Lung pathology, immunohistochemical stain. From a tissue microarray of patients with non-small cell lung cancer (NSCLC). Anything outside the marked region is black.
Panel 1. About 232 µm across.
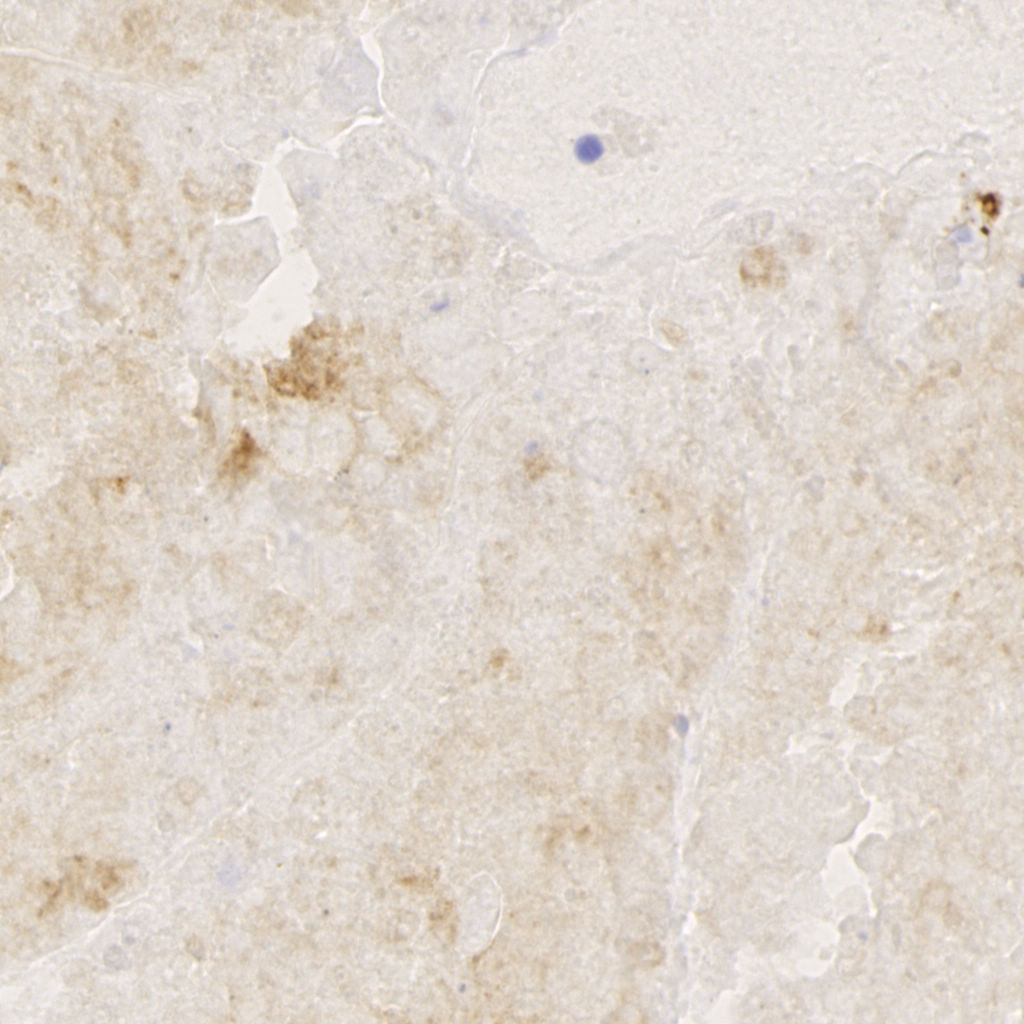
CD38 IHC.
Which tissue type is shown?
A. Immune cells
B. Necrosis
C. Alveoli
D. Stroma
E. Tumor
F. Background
B. Necrosis
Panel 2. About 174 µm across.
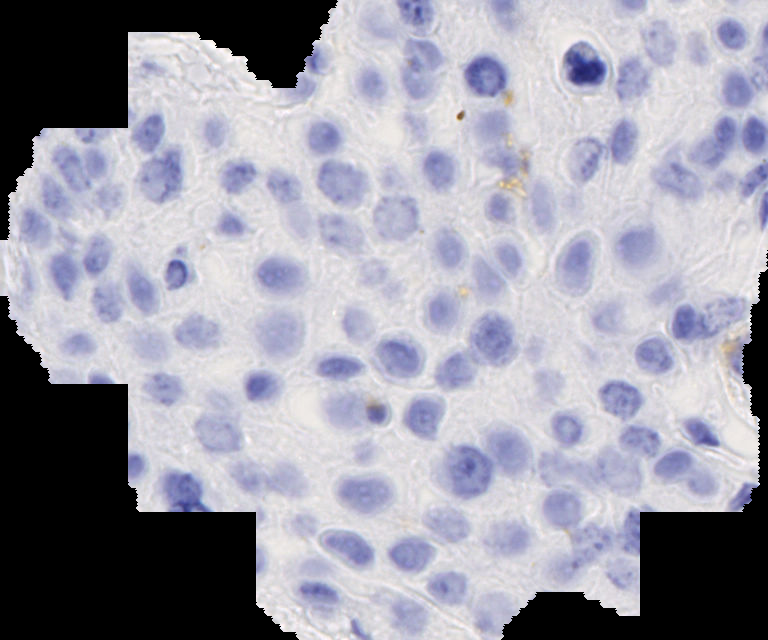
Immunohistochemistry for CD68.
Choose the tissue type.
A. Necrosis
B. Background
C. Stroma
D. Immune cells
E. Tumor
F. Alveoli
E. Tumor